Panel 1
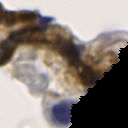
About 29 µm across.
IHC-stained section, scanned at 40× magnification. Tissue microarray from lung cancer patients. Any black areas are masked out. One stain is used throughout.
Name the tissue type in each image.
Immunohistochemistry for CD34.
Alveoli.
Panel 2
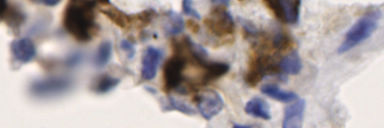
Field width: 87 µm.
Alveoli.